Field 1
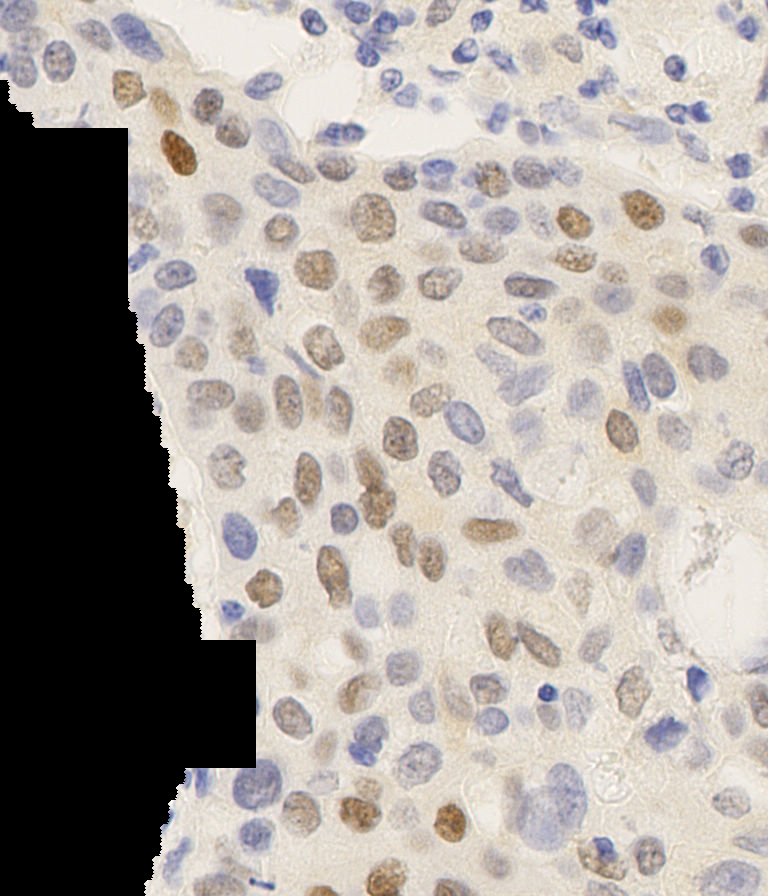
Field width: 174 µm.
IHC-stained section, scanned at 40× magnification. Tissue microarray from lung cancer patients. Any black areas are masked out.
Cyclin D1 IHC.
Predominantly tumor.
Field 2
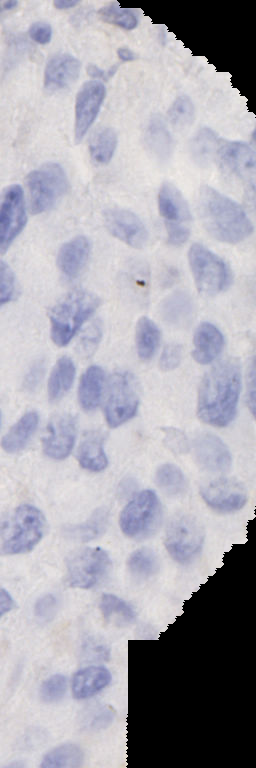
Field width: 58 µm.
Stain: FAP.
This field shows tumor.
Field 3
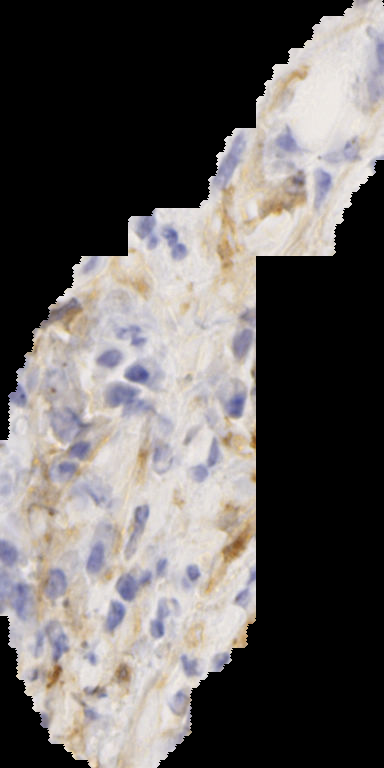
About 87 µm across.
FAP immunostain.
Tissue type: stromal tissue.
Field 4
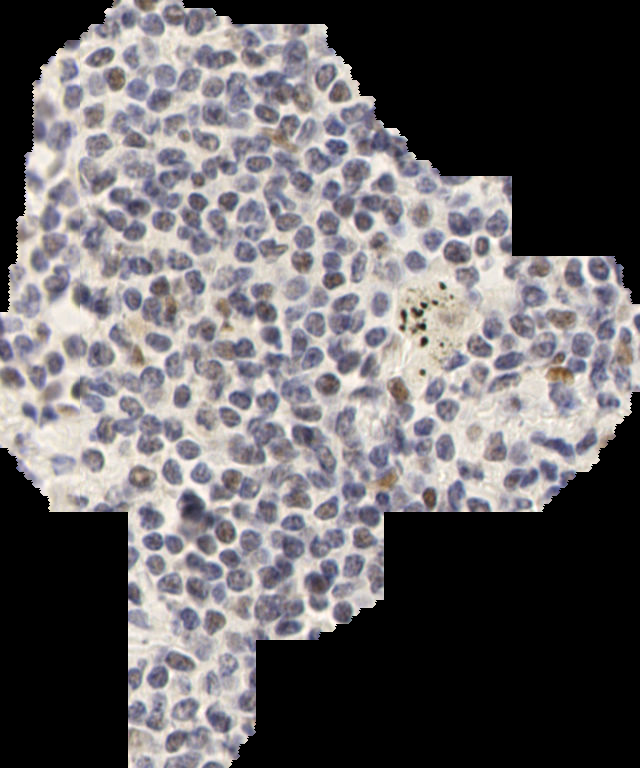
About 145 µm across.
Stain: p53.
This field shows immune cells.